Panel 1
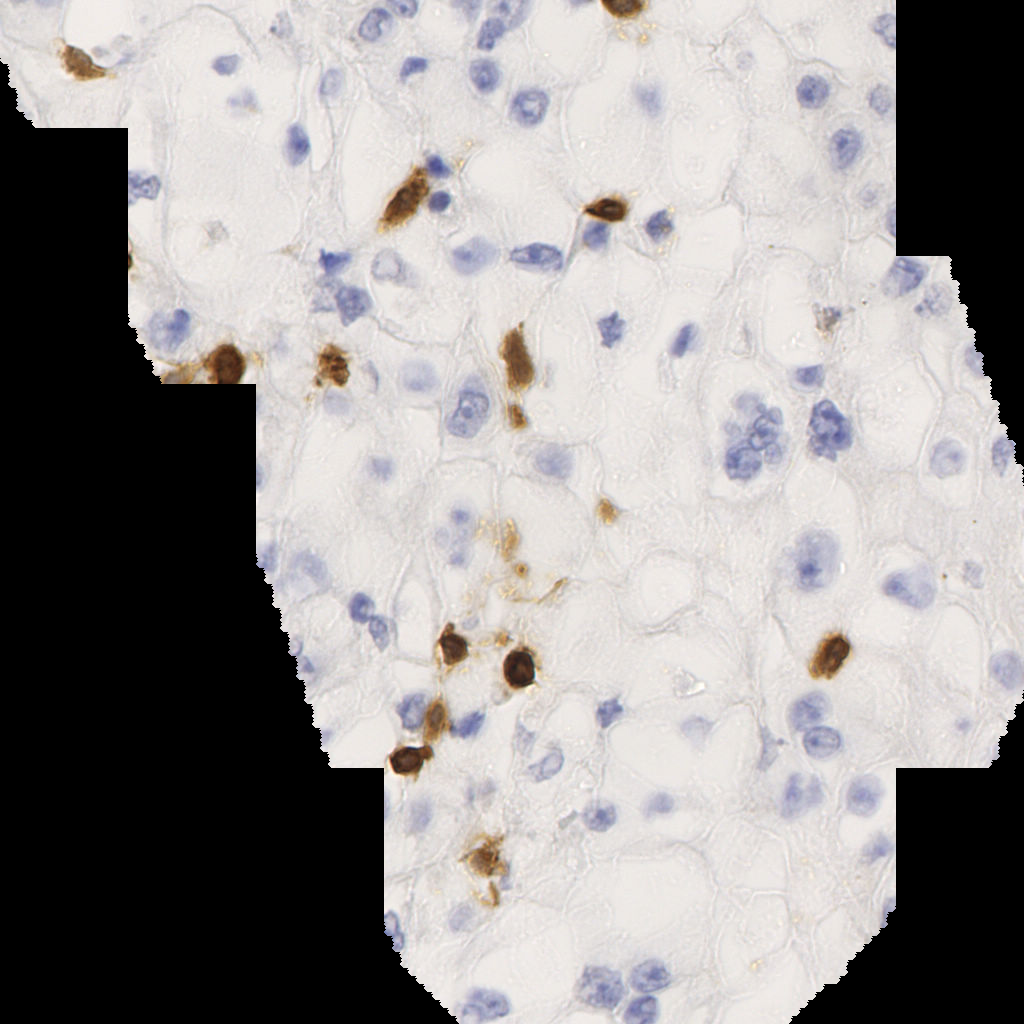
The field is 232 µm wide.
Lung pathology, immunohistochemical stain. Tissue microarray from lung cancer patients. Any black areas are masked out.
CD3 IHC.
Tumor tissue.
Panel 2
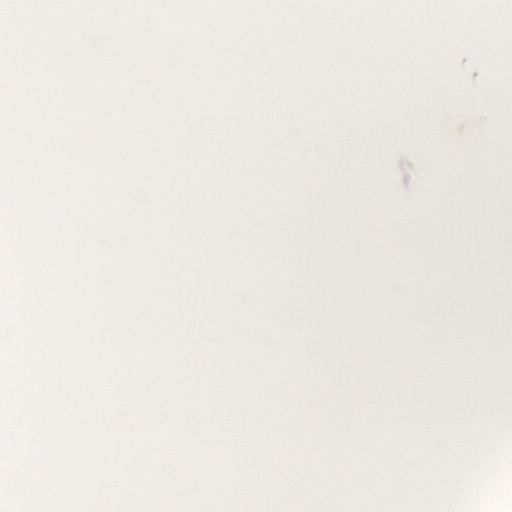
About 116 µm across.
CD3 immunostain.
Background.